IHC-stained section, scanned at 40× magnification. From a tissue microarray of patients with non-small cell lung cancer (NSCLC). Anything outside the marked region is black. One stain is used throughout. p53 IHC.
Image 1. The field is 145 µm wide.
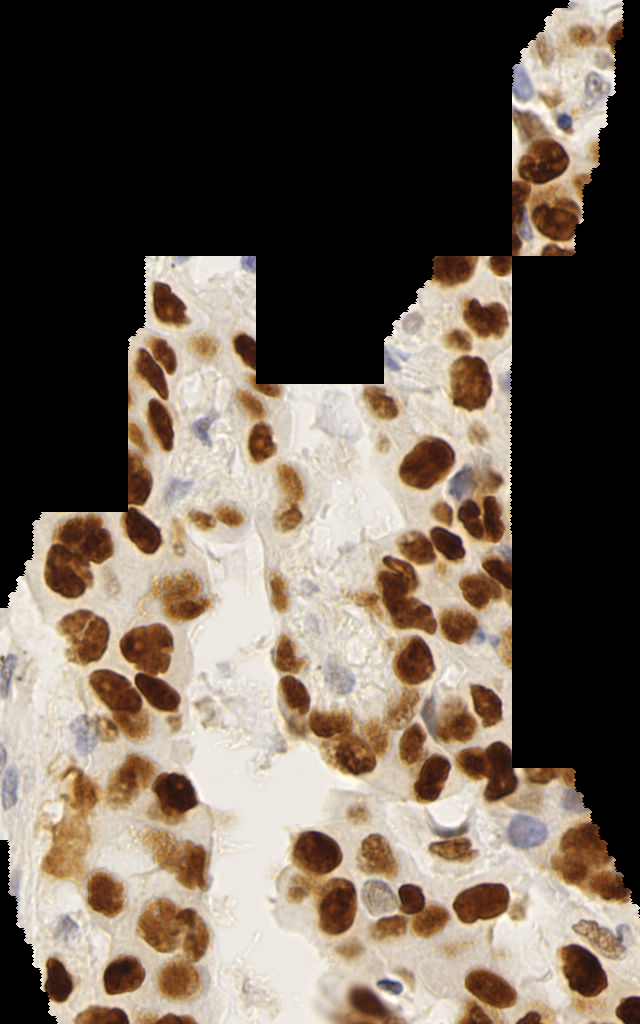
Tissue type: tumor tissue.
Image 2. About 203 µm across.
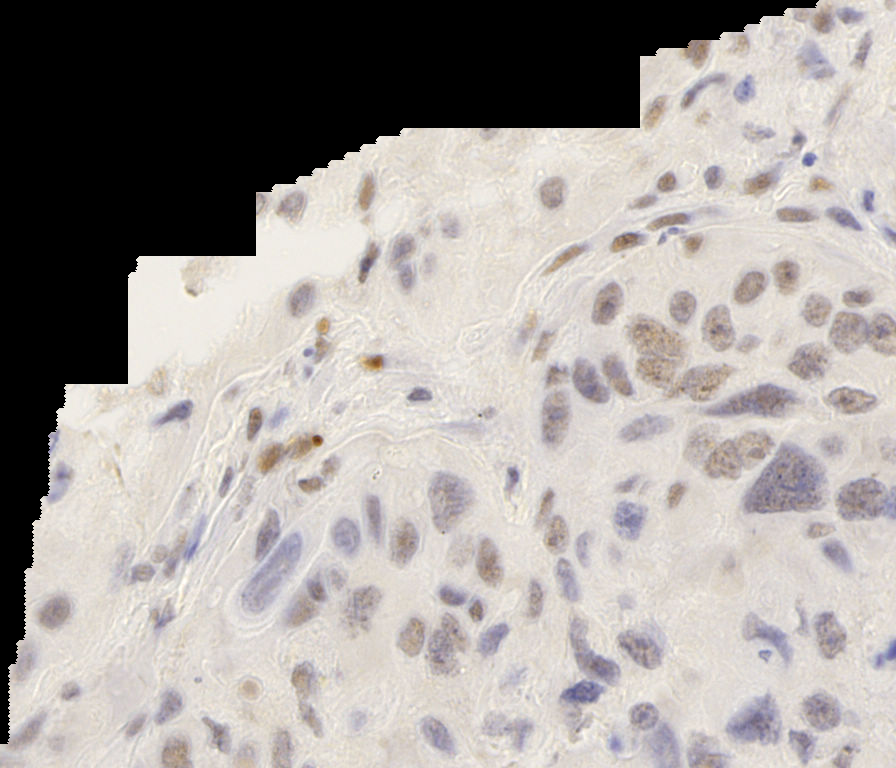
Tissue type: tumor tissue.
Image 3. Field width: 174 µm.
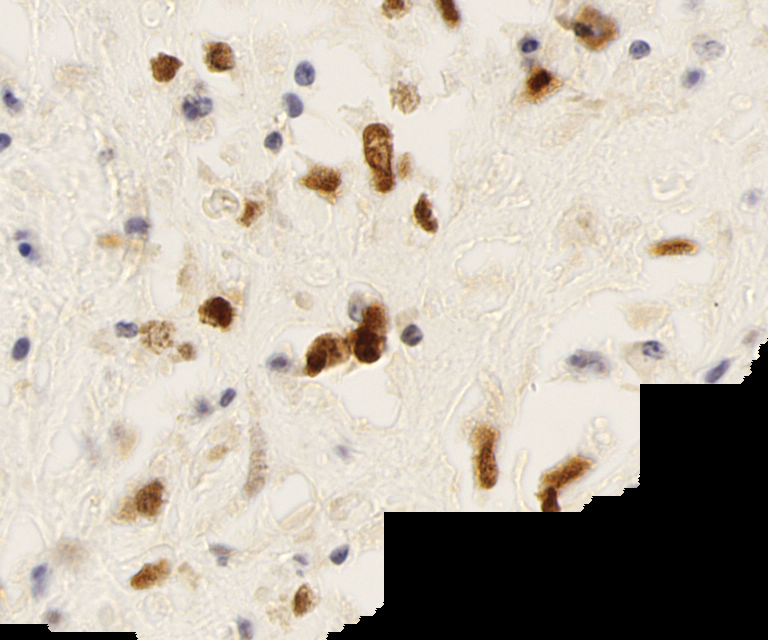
Stromal tissue.